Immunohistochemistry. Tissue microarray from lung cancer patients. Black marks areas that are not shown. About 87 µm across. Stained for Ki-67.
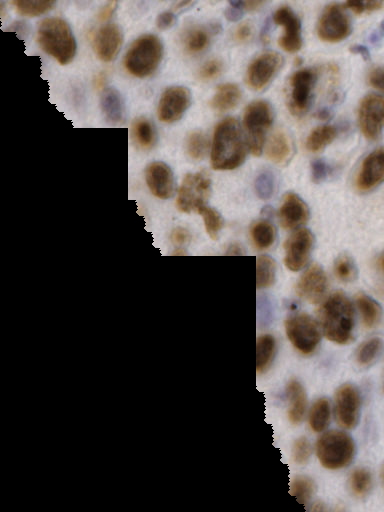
{"tissue": "tumor"}